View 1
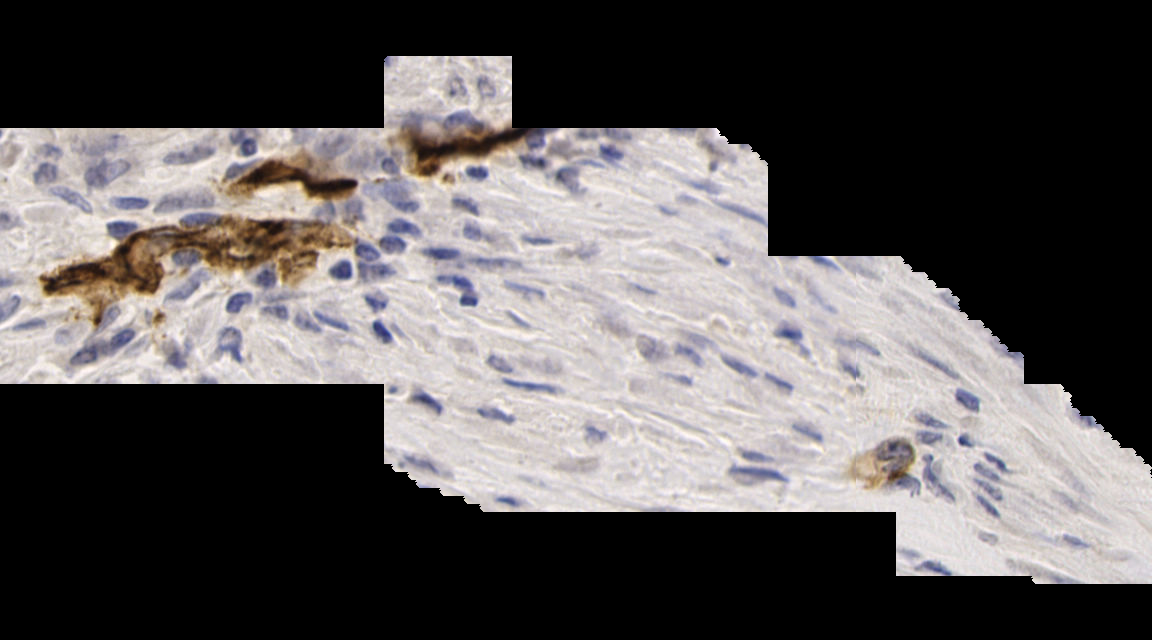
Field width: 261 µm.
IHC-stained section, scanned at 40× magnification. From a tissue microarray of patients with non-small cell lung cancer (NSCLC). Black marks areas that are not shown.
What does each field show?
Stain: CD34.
Stroma.
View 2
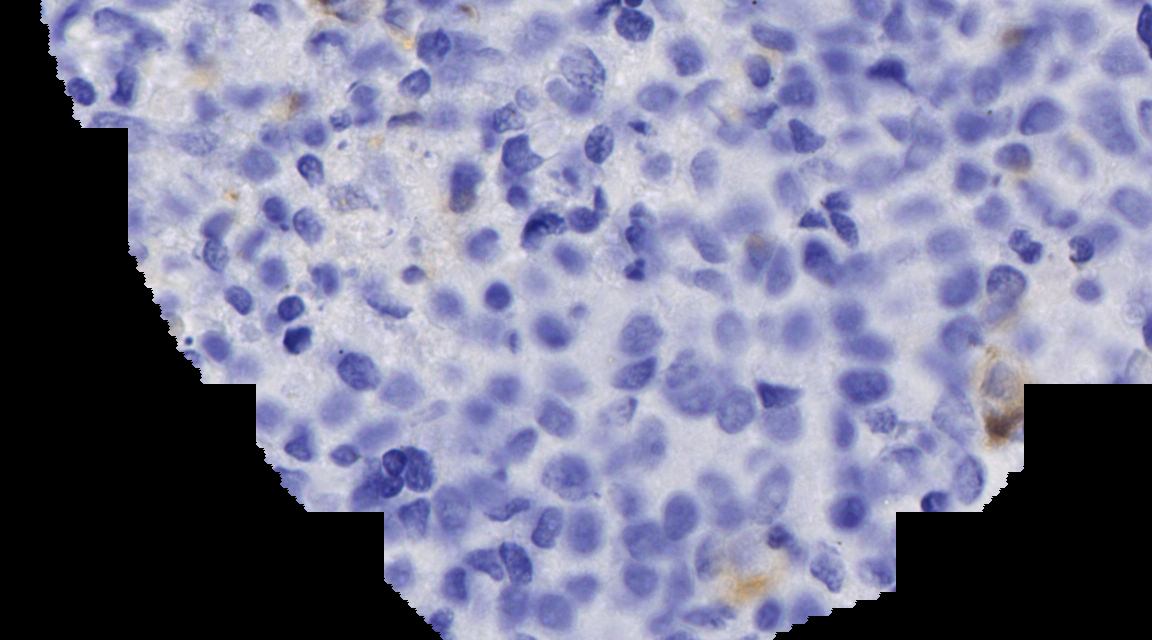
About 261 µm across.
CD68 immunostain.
Tumor.
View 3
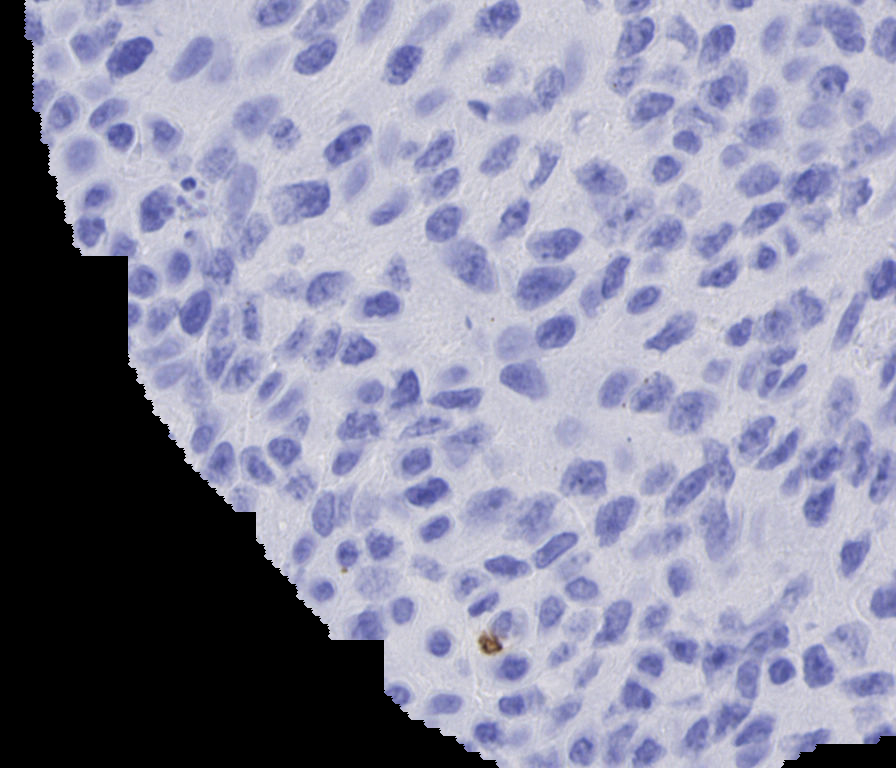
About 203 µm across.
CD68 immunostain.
Tumor.
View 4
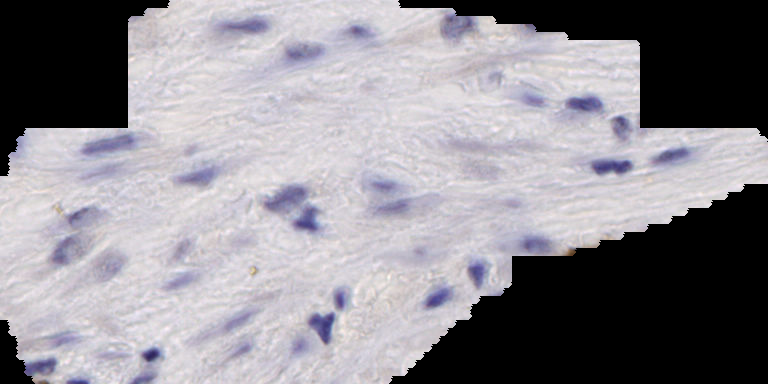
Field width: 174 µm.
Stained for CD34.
Stroma.